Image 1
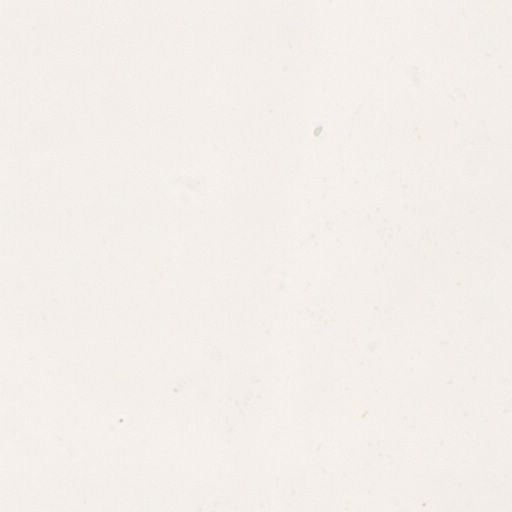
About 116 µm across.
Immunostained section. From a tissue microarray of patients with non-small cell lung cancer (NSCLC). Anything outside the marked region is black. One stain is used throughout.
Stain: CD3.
Tissue type: background.
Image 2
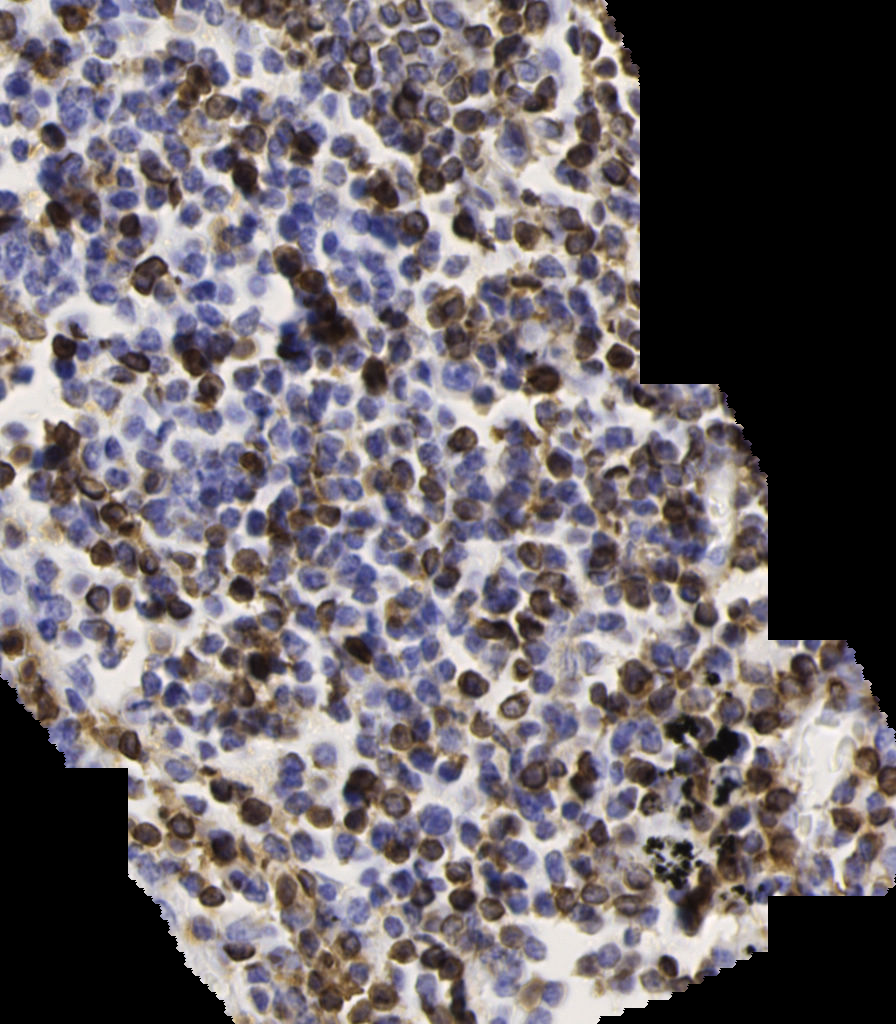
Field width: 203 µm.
Tissue type: immune cells.